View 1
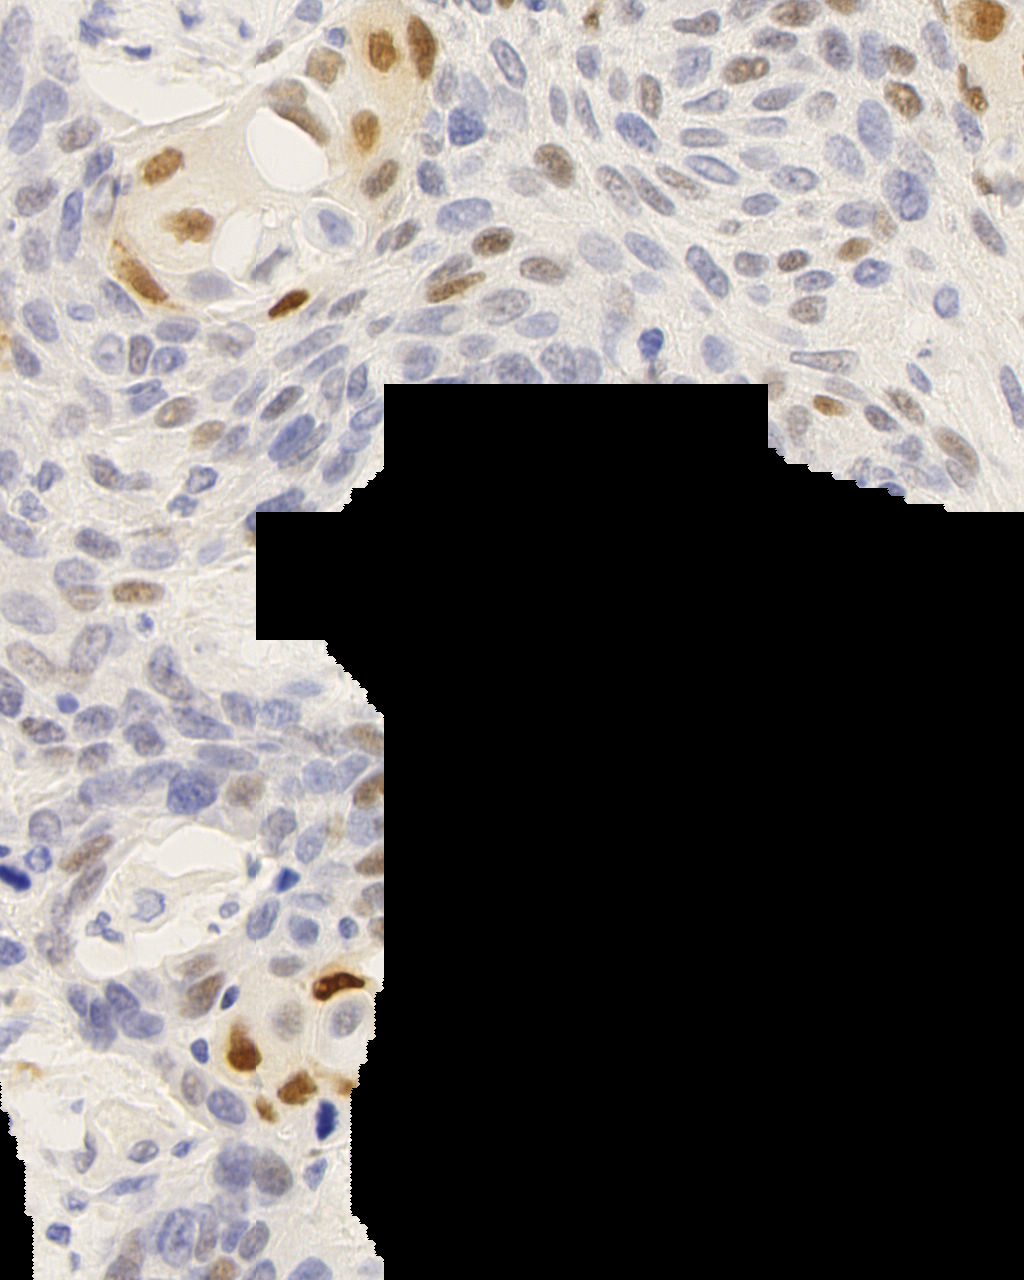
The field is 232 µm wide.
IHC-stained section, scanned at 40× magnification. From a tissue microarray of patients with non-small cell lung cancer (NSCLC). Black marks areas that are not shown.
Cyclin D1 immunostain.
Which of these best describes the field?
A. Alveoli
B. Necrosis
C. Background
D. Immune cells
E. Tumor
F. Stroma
E. Tumor
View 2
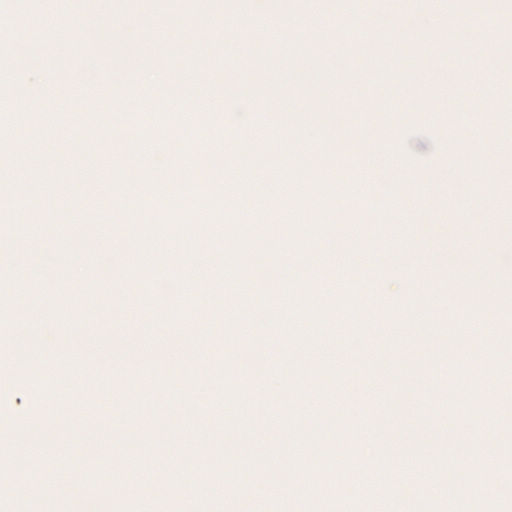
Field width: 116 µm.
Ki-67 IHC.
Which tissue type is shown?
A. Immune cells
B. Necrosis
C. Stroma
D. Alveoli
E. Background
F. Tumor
E. Background